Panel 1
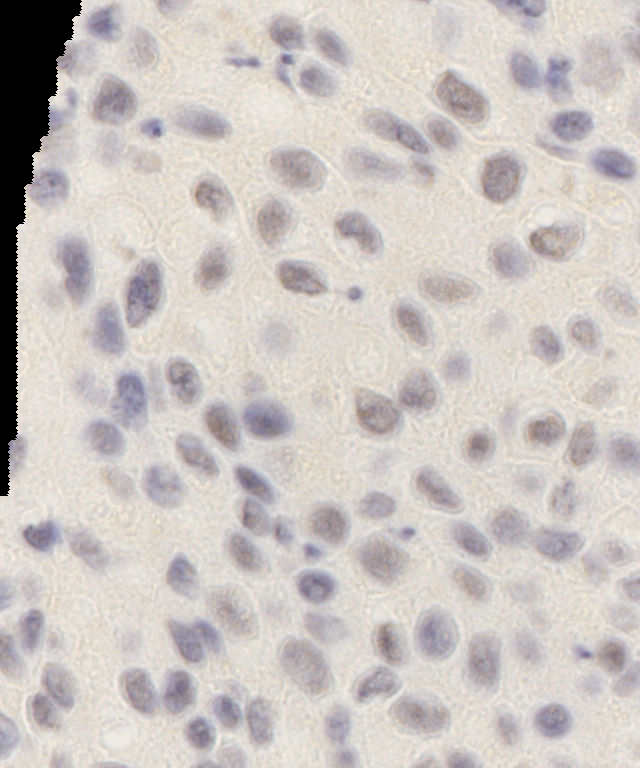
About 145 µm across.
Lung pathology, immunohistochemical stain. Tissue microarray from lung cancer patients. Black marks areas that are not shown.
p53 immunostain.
The region was marked as tumor tissue.
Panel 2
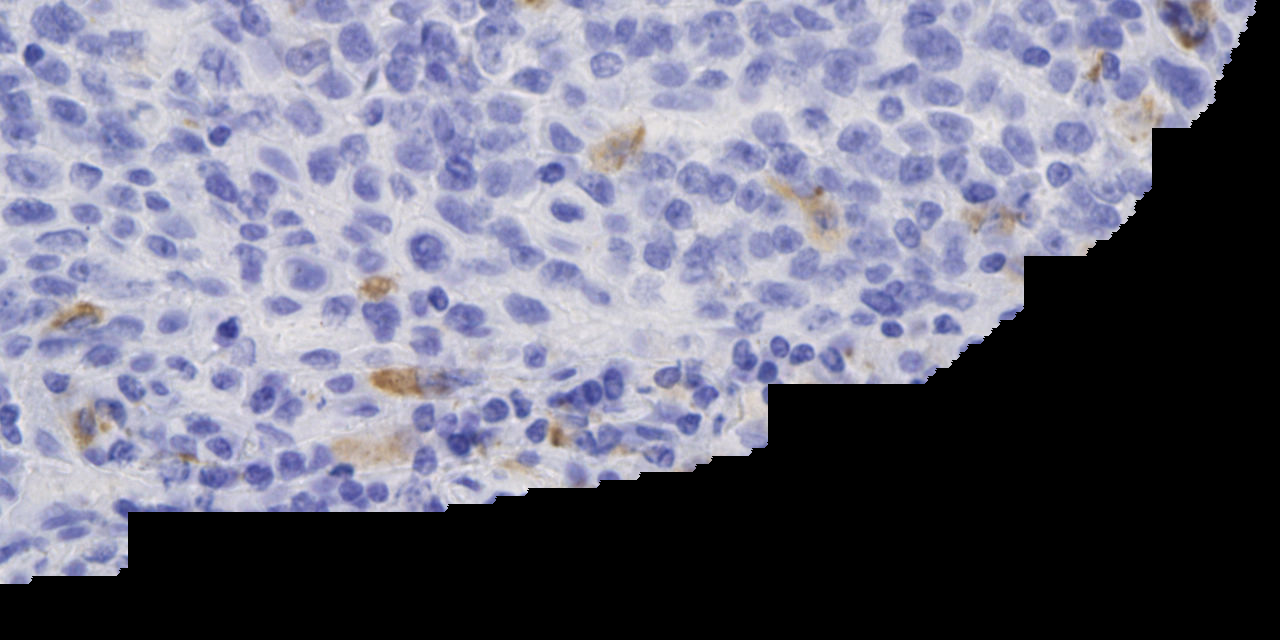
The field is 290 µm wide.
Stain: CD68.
Predominantly tumor tissue.
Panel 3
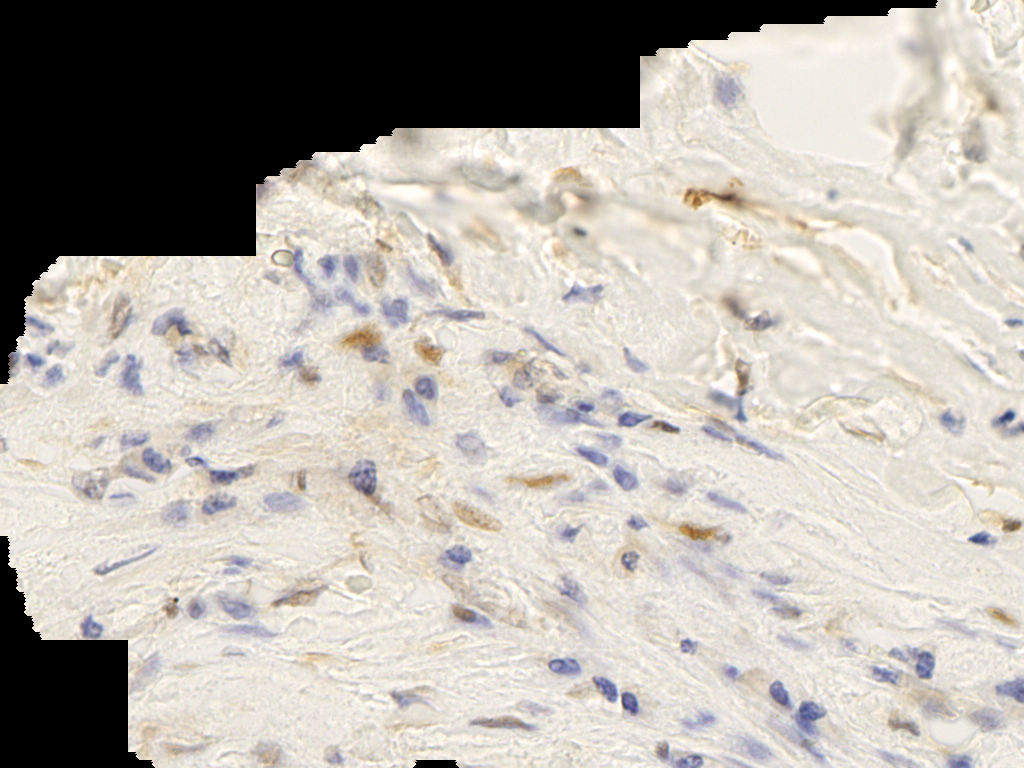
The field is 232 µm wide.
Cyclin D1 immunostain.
The field consists mainly of stromal tissue.